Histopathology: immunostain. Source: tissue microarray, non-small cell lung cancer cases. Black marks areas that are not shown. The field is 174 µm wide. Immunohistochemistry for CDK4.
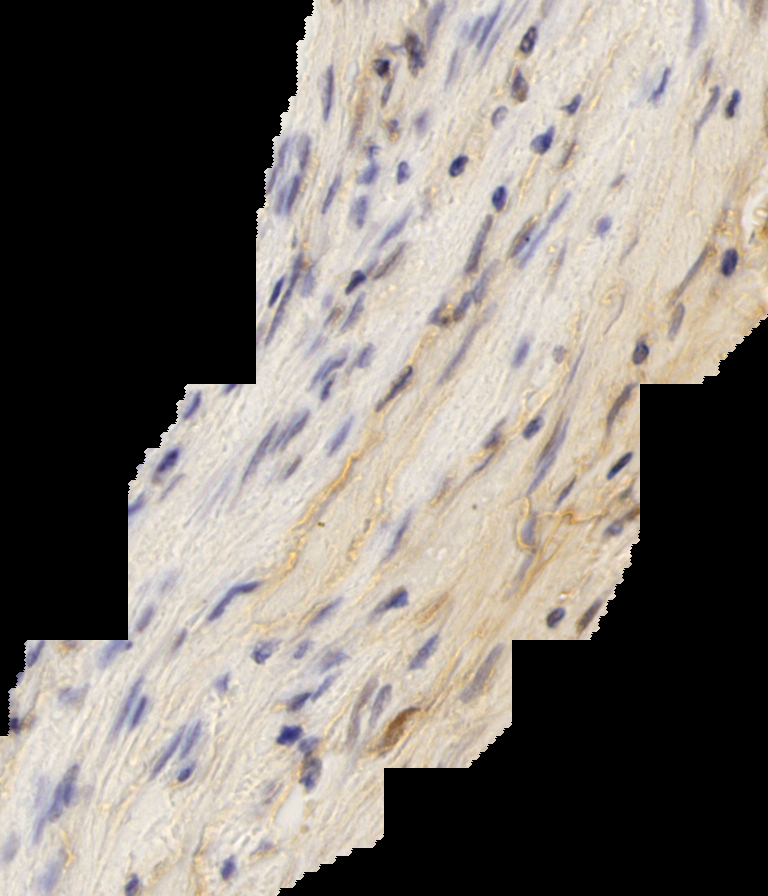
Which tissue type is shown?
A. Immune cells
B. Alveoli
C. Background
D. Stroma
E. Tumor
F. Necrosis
D. Stroma